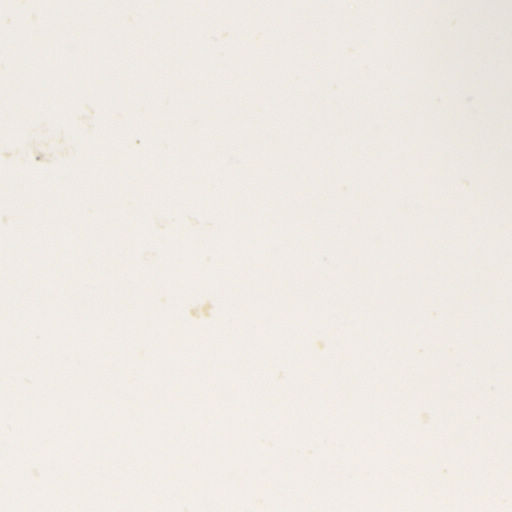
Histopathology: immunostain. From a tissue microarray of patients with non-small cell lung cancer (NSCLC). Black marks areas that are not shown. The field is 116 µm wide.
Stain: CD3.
Tissue type: background.